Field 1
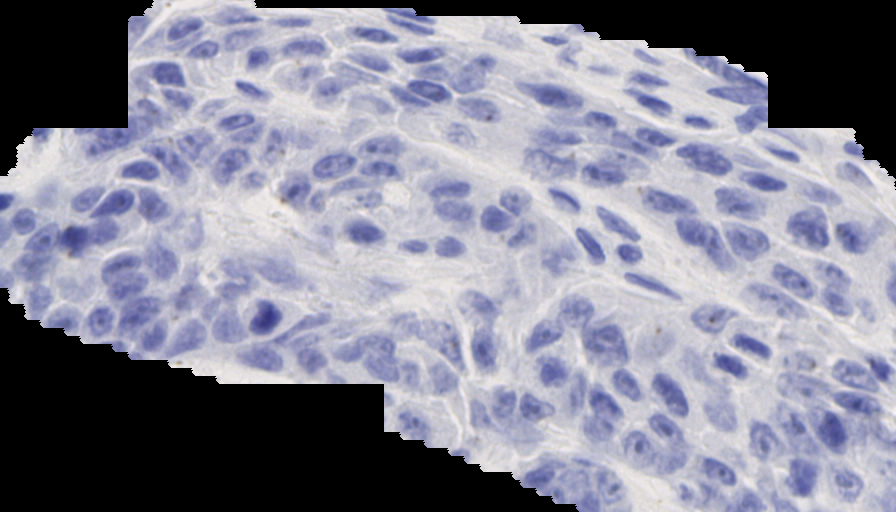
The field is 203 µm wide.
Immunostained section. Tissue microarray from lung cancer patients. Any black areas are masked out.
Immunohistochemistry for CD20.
This field shows tumor tissue.
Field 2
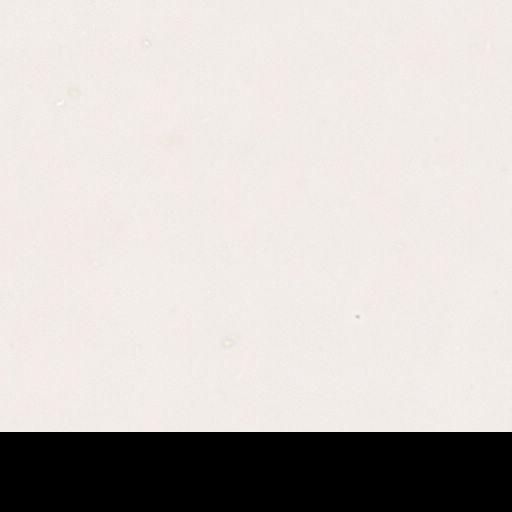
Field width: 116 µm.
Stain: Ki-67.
Tissue type: background.
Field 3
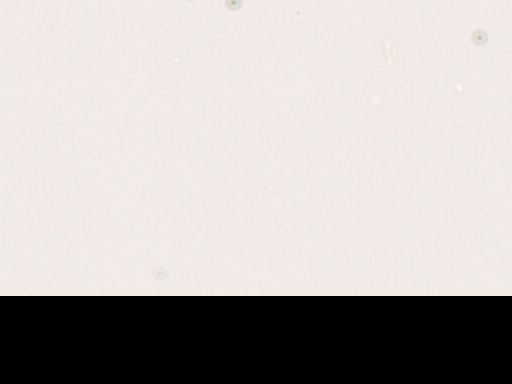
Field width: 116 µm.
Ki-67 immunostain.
Background.
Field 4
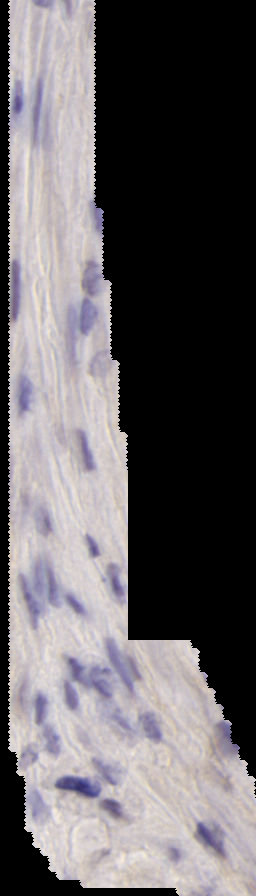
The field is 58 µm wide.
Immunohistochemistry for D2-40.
The field consists mainly of stroma.
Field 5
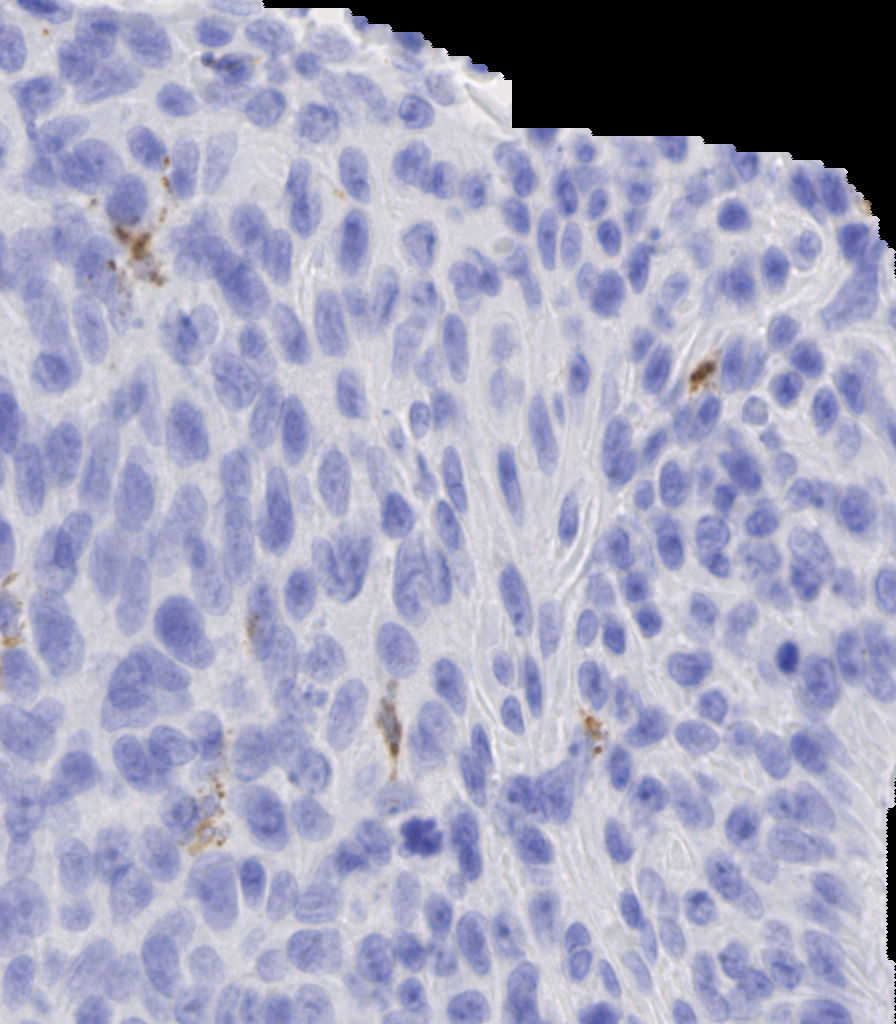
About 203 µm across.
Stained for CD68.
Tissue type: tumor tissue.
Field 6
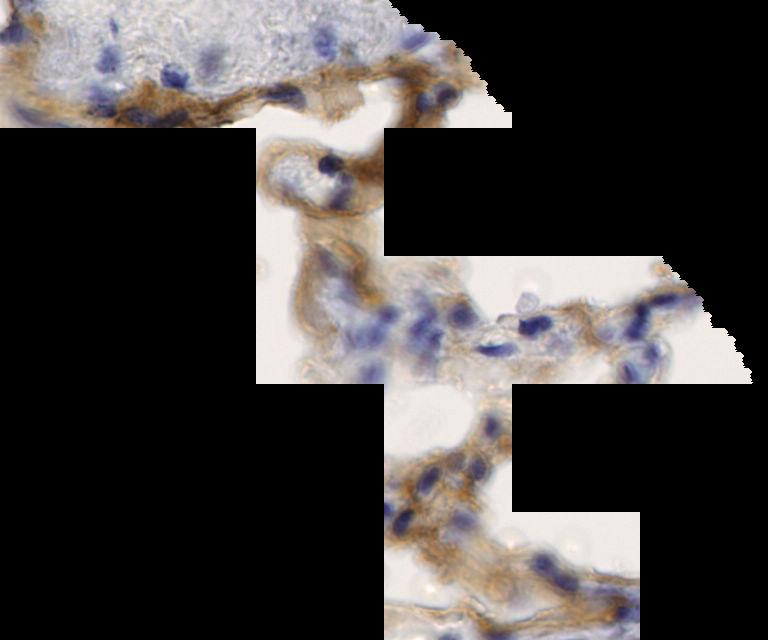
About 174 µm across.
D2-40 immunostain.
Tissue type: alveolar tissue.